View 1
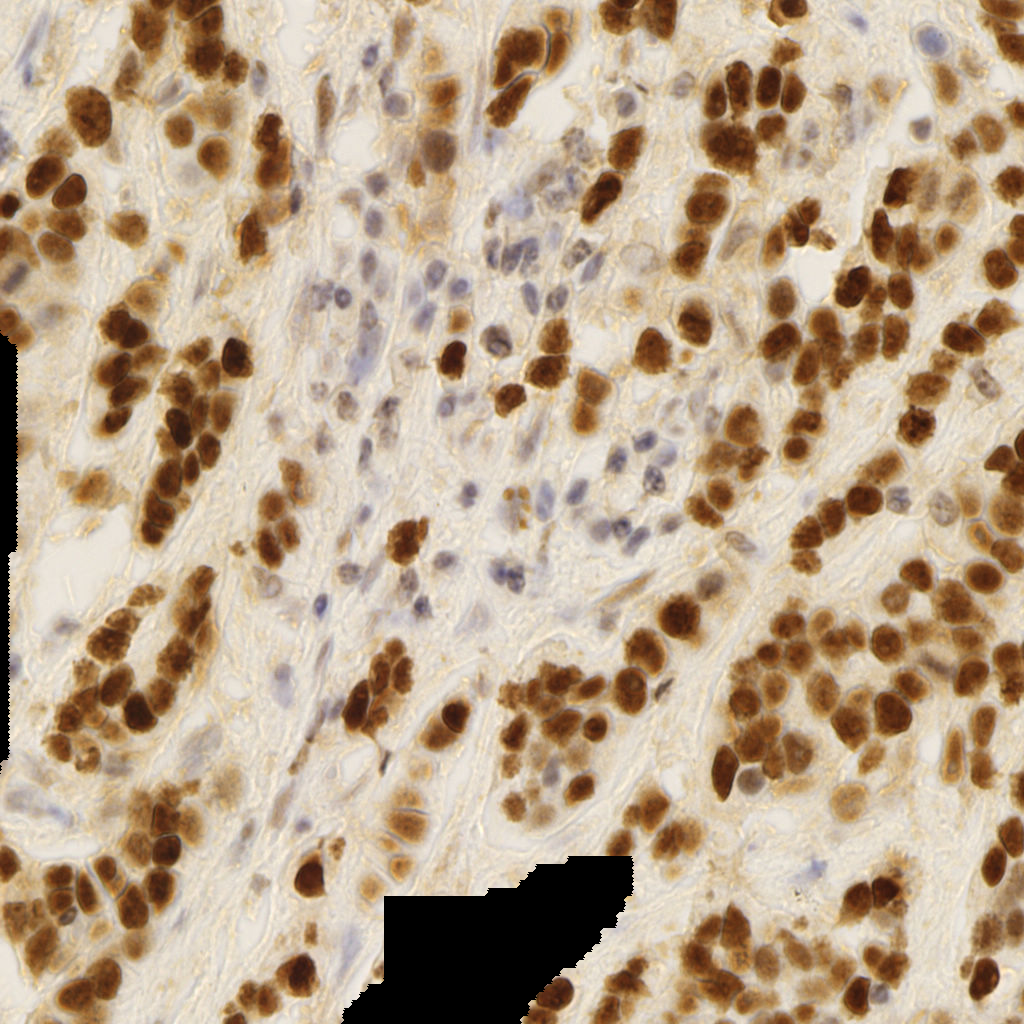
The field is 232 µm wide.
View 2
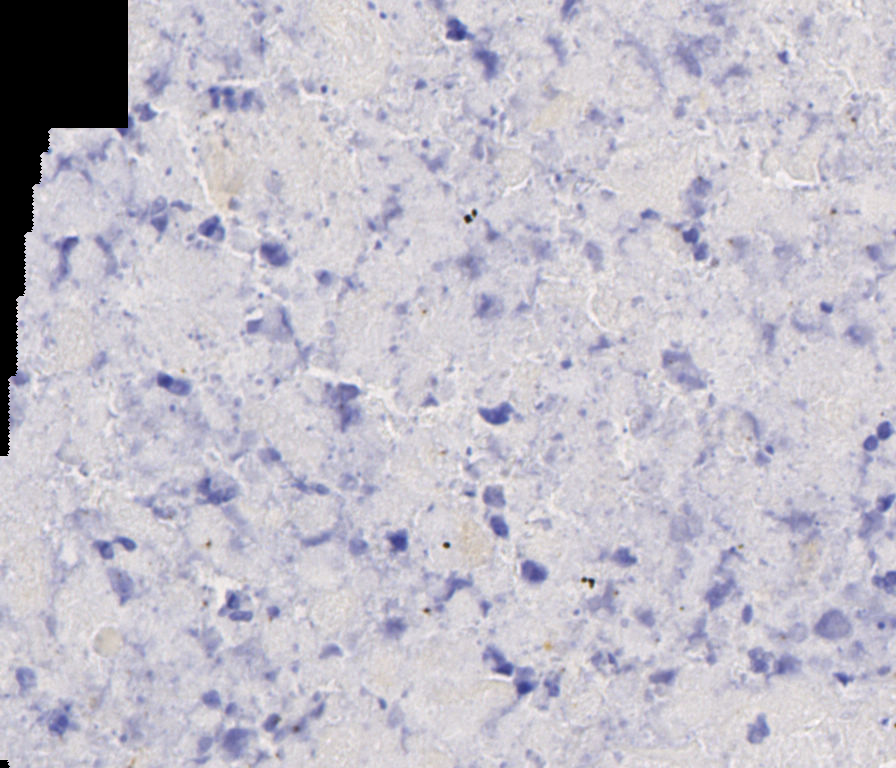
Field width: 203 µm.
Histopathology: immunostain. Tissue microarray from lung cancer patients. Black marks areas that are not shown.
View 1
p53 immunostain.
Predominantly tumor tissue.
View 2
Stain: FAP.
This field shows necrosis.